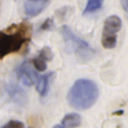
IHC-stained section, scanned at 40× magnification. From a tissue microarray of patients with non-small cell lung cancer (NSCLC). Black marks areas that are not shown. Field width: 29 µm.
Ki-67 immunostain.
This field shows alveoli.